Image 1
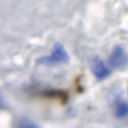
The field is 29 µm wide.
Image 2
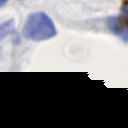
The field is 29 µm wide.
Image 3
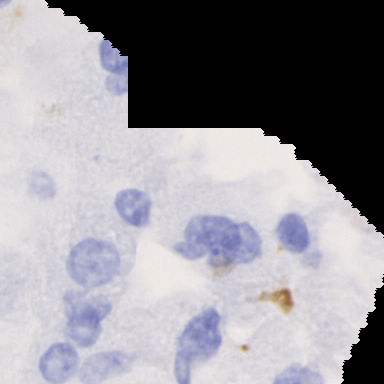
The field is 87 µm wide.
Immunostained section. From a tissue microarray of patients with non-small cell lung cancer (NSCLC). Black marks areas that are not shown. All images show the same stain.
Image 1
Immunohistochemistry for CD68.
The field consists mainly of alveoli.
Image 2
Tissue type: alveoli.
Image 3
The region was marked as tumor tissue.